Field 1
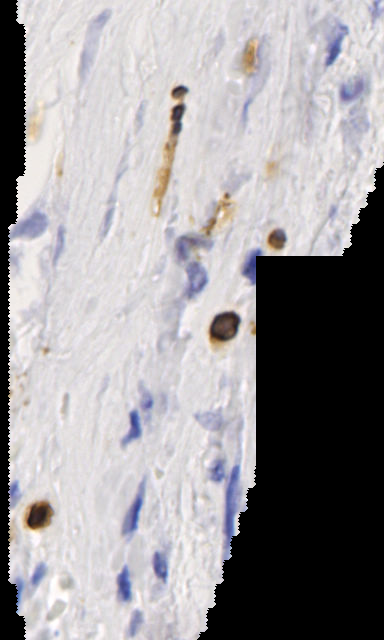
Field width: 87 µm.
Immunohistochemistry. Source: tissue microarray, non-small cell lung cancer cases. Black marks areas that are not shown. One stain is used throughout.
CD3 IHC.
The field consists mainly of stroma.
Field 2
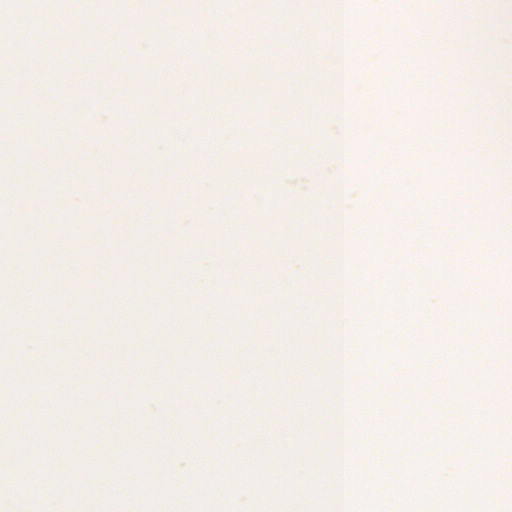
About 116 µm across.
Background.
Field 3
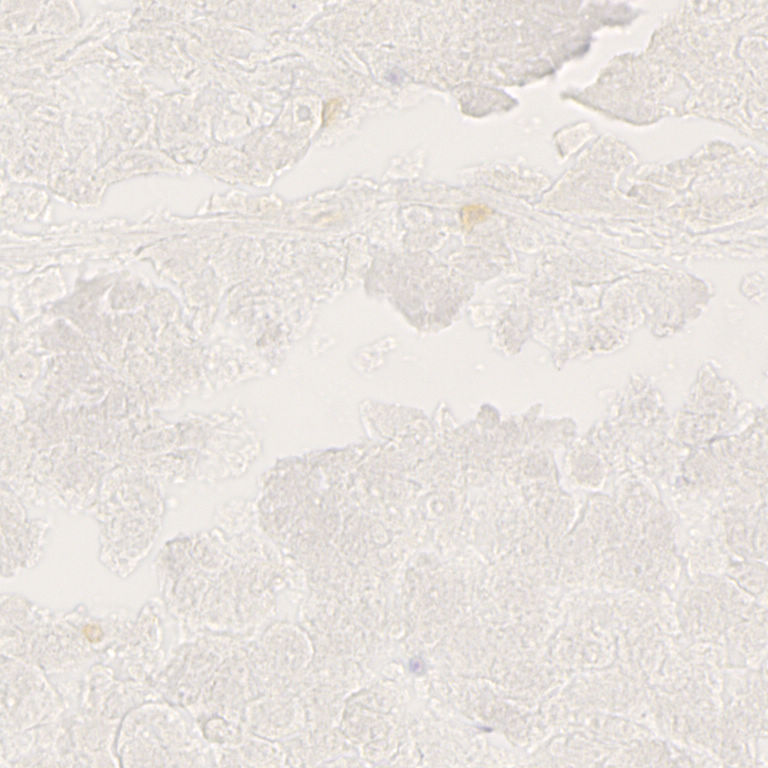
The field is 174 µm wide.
Predominantly necrotic tissue.
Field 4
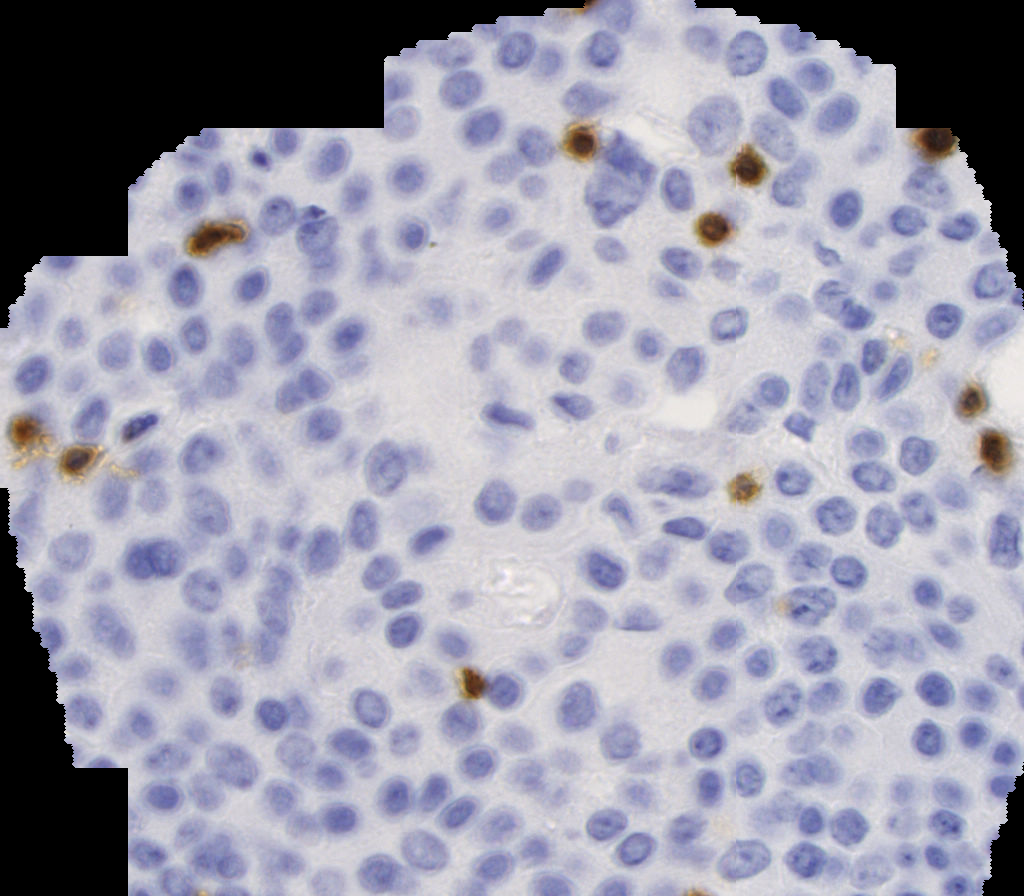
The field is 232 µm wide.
Tumor tissue.
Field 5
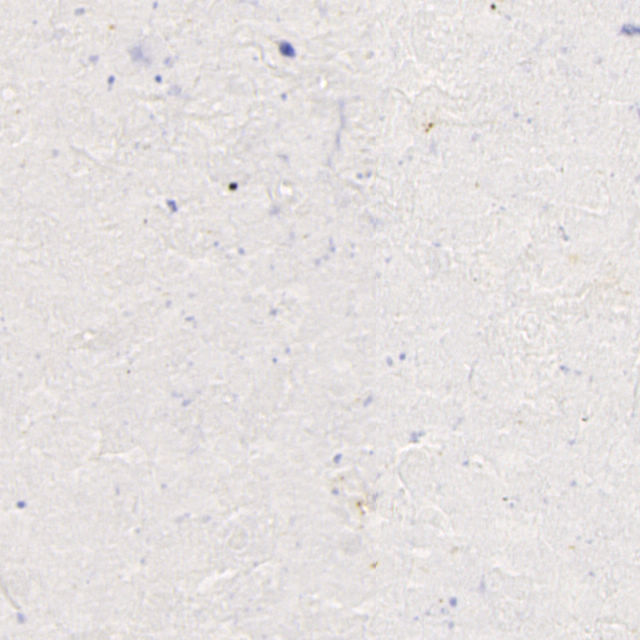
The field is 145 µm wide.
Tissue type: necrotic tissue.
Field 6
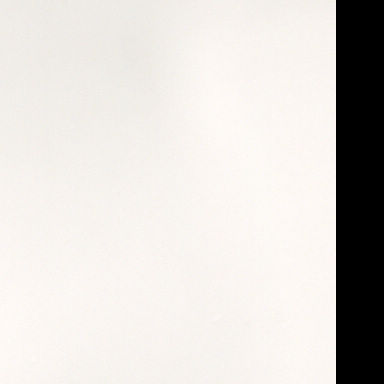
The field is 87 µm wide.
Background.